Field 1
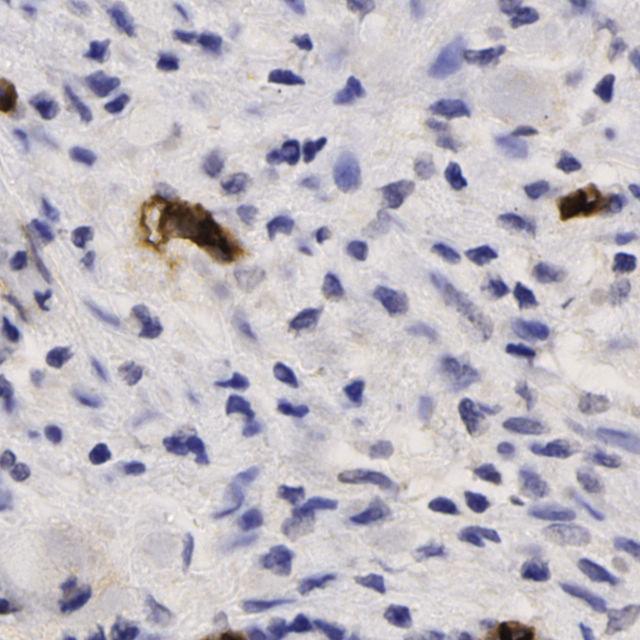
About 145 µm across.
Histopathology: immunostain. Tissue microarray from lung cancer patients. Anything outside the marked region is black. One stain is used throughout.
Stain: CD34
Tissue: stroma
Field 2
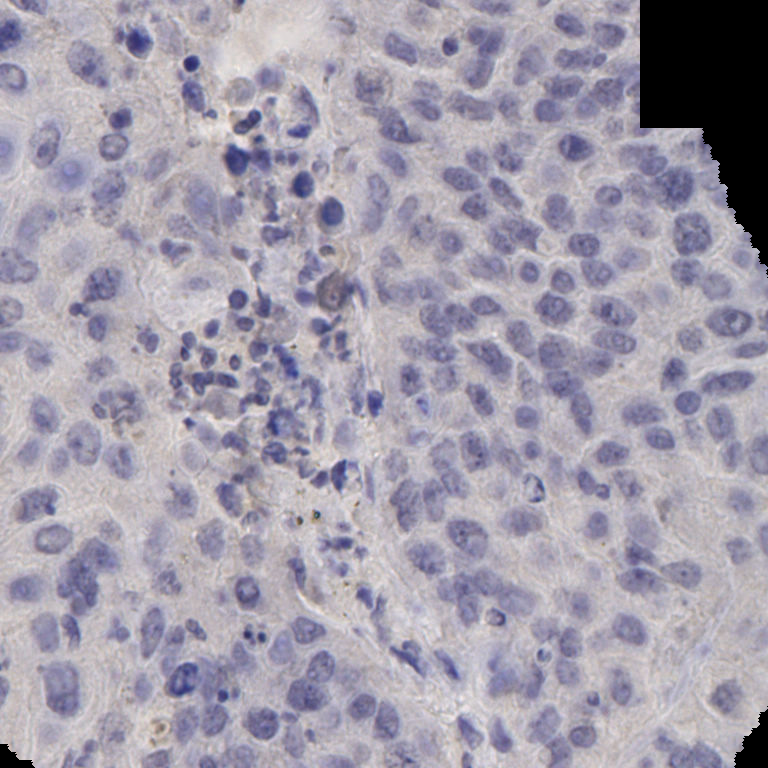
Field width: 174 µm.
Tissue: tumor